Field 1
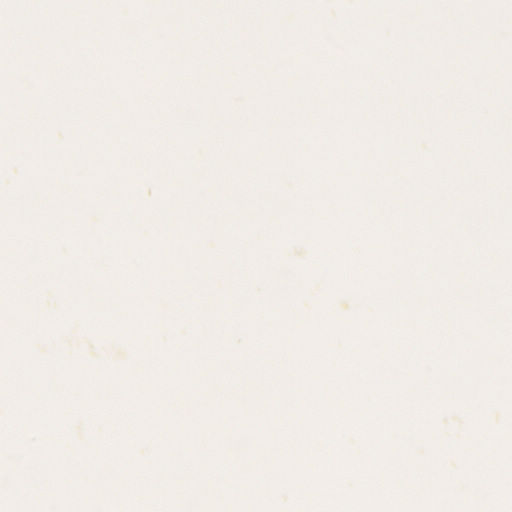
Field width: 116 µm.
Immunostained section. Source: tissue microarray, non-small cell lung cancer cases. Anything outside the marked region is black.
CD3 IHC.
Tissue type: background.
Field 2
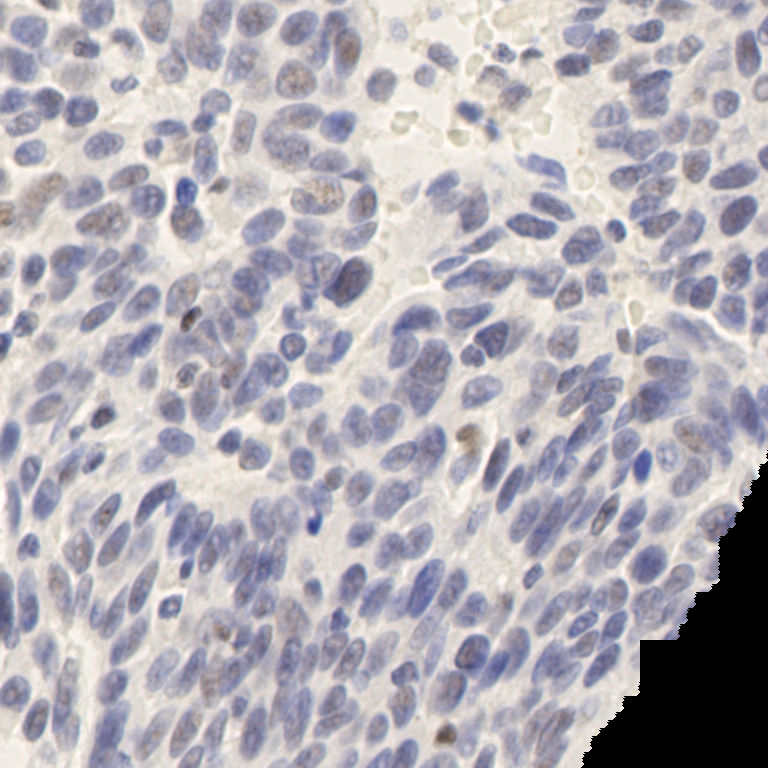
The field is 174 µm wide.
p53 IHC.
Predominantly tumor cells.